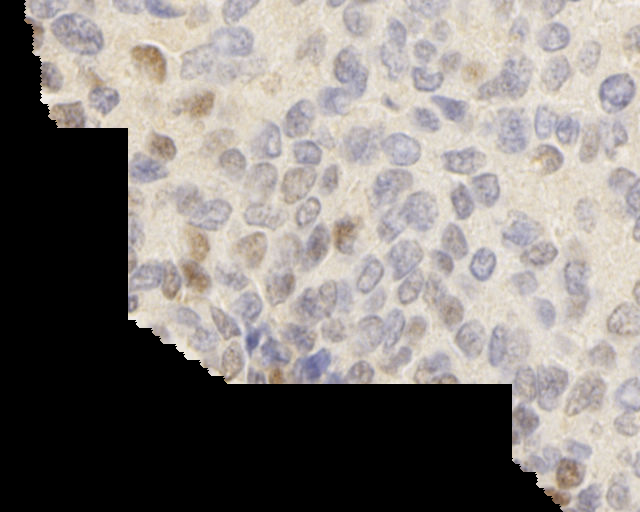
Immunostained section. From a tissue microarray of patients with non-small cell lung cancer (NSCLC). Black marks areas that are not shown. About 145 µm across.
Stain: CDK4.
{"tissue": "tumor"}